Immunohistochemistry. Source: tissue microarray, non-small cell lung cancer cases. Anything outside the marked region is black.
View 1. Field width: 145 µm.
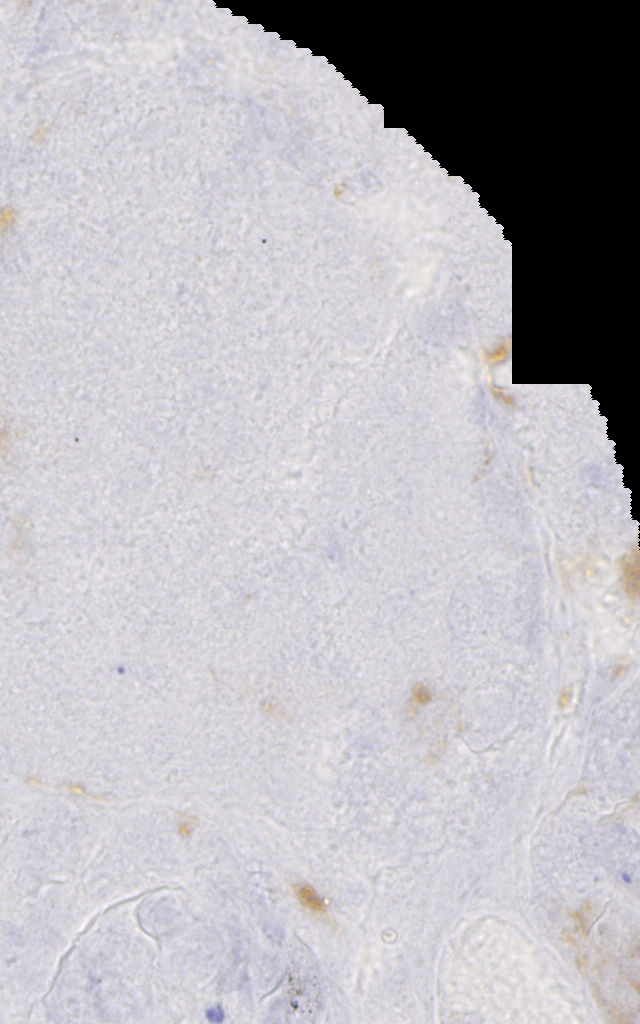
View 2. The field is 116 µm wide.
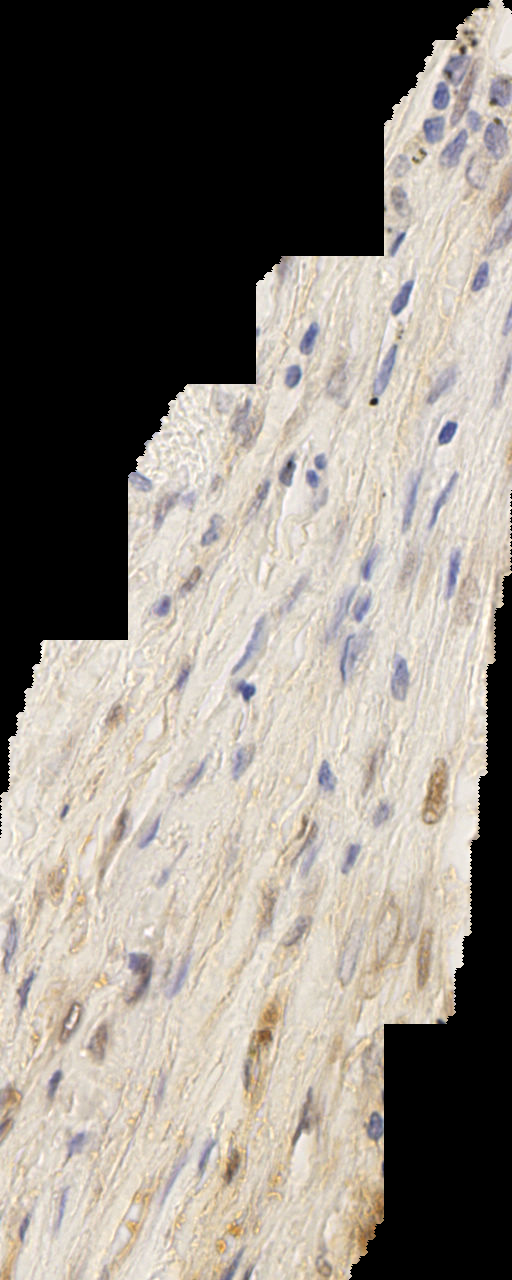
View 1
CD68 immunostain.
Necrosis.
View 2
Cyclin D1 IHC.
The field consists mainly of stroma.